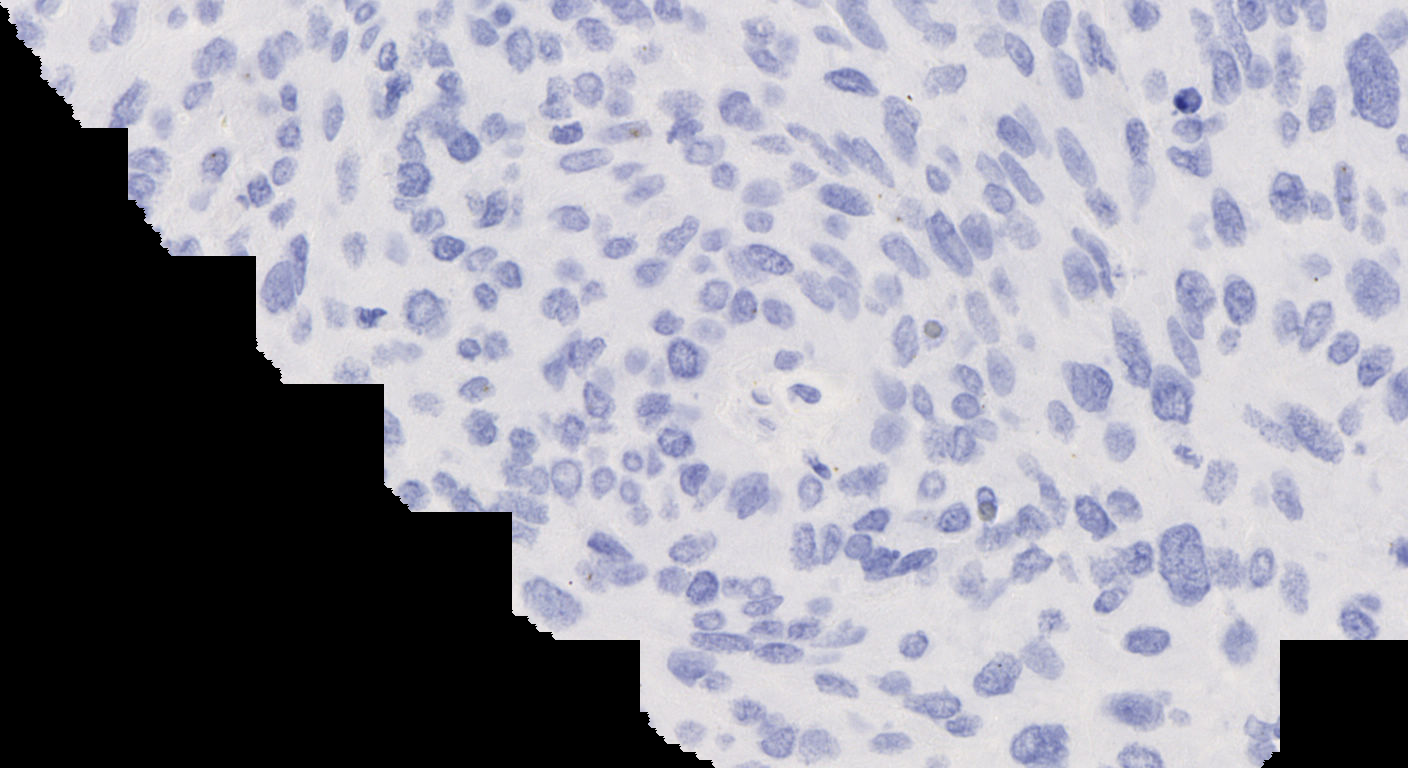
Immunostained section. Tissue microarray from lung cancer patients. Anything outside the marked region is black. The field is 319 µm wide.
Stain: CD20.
Tissue type: tumor tissue.